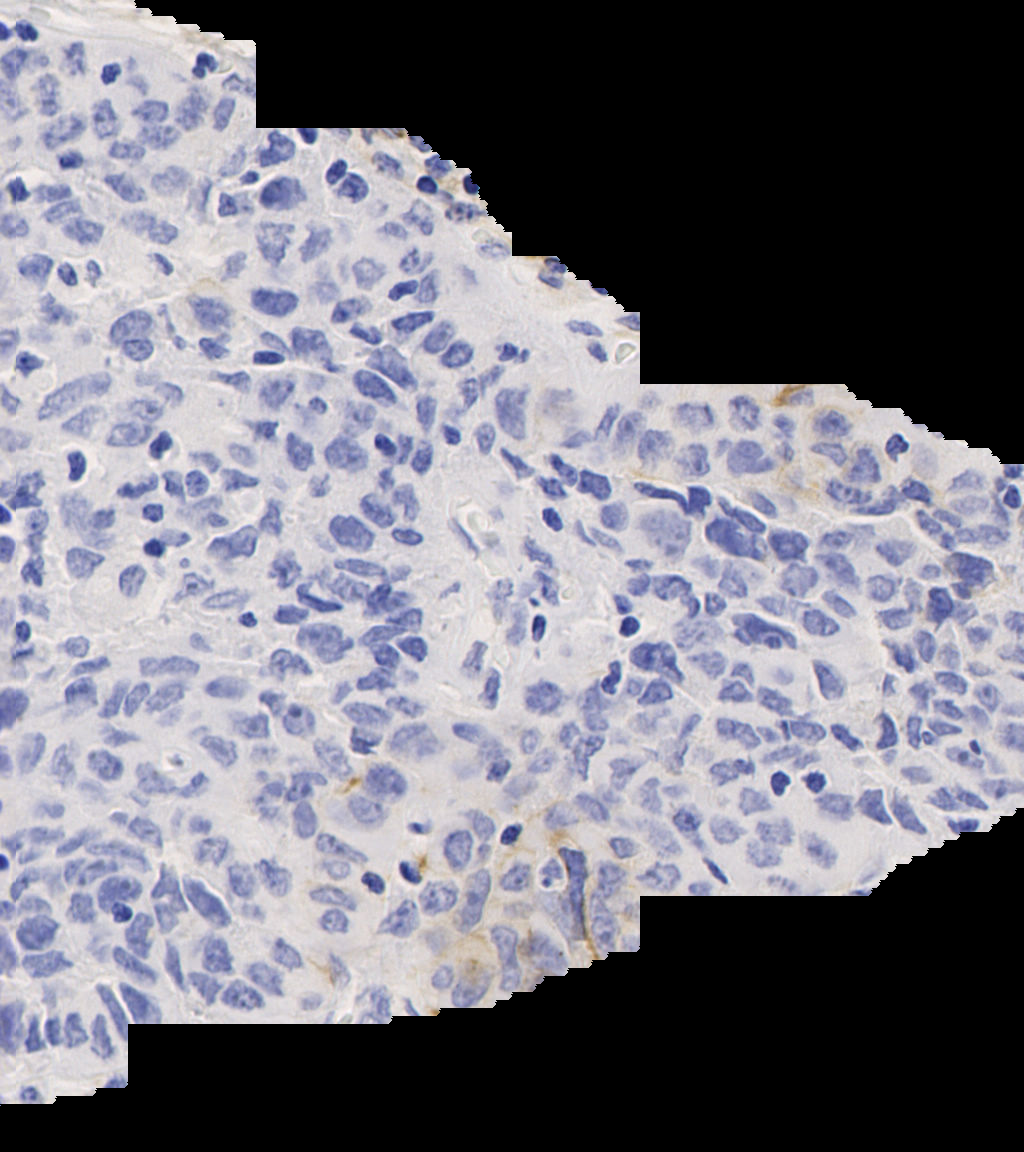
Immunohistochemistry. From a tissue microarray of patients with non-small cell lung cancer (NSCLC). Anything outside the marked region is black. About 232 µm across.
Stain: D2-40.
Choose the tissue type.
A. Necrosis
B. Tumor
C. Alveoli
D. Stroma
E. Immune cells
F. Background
B. Tumor